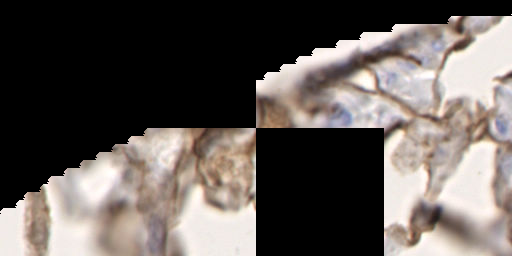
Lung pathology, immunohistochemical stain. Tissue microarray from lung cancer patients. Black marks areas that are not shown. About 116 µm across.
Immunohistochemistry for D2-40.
The field consists mainly of alveolar tissue.